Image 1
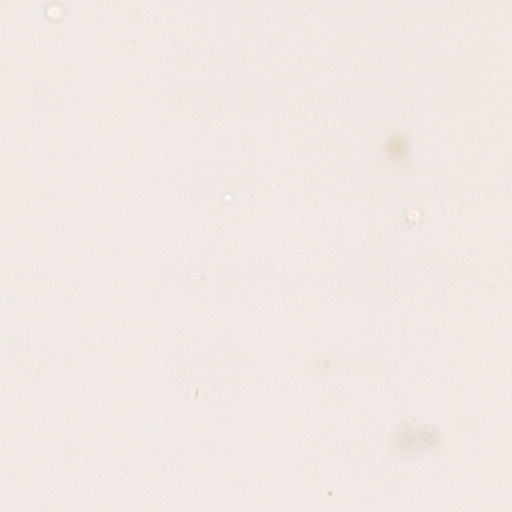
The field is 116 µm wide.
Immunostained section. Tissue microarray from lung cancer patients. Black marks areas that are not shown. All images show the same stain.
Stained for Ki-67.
{"tissue": "background"}
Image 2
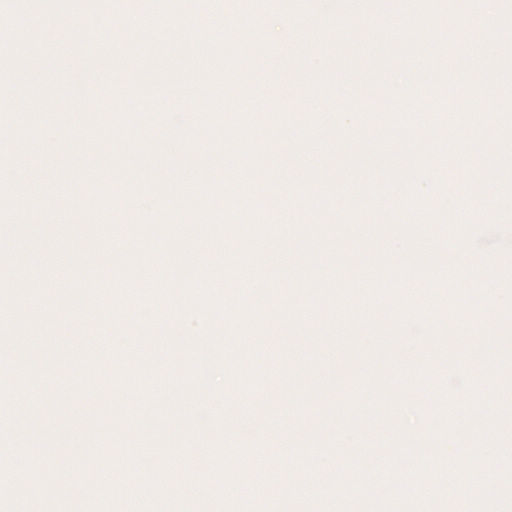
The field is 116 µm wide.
{"tissue": "background"}
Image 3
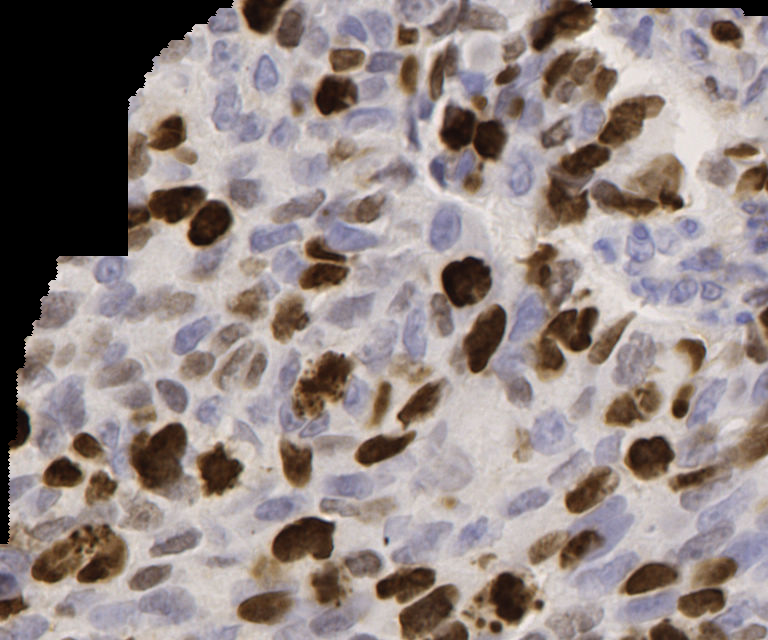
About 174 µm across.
{"tissue": "tumor"}
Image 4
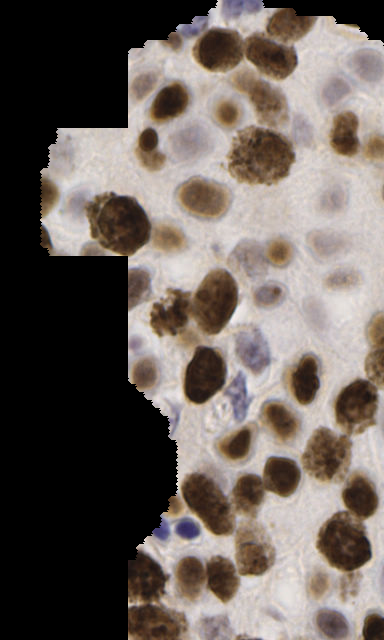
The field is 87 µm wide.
{"tissue": "tumor"}